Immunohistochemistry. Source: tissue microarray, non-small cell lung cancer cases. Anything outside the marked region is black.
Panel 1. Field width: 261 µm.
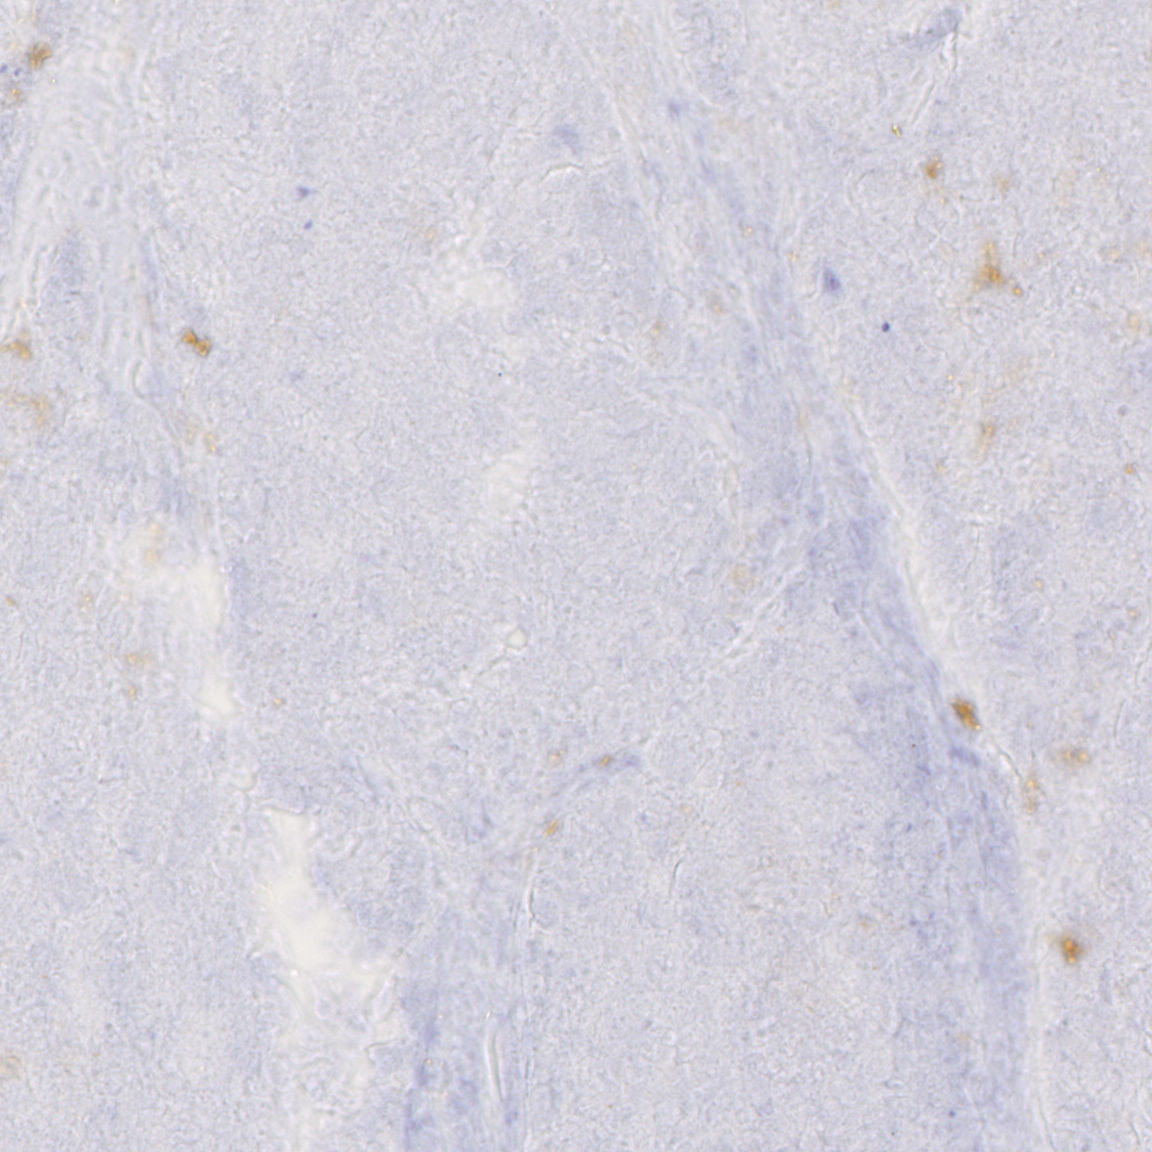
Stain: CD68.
This field shows necrotic tissue.
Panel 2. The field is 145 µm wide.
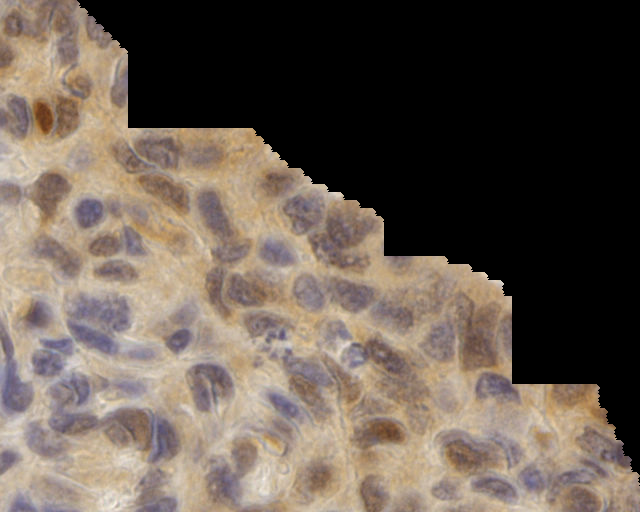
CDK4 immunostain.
The field consists mainly of tumor tissue.
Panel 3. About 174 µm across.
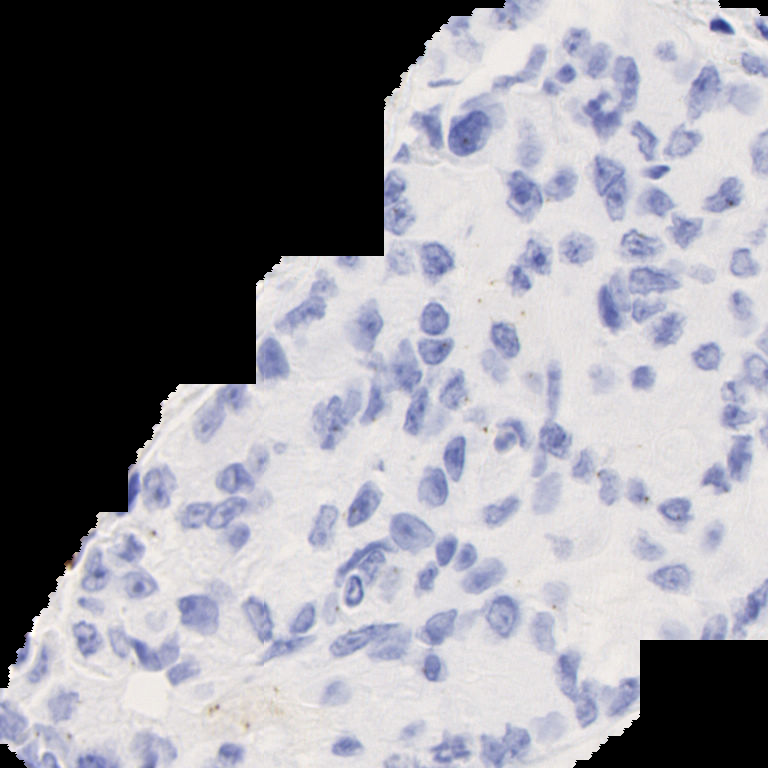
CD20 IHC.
Tumor tissue.
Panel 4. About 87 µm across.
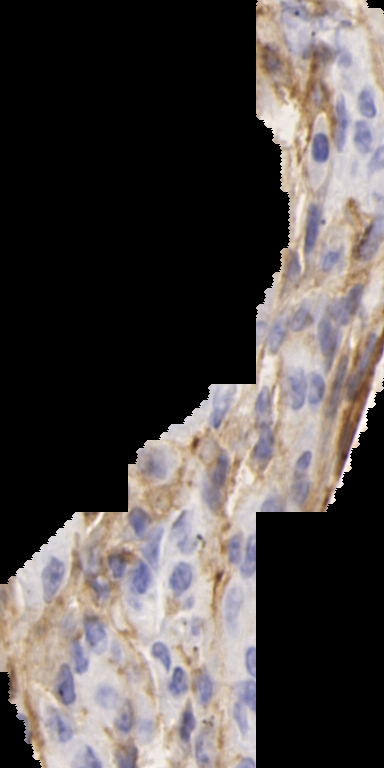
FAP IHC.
The region was marked as stroma.